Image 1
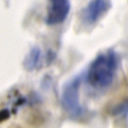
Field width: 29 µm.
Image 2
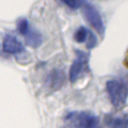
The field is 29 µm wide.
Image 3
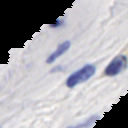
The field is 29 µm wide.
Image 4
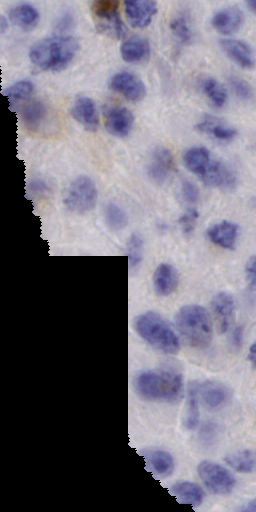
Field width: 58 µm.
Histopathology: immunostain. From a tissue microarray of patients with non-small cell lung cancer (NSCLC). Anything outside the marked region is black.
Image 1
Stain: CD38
Tissue: alveoli
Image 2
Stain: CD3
Tissue: alveoli
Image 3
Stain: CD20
Tissue: stroma
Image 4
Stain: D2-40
Tissue: tumor